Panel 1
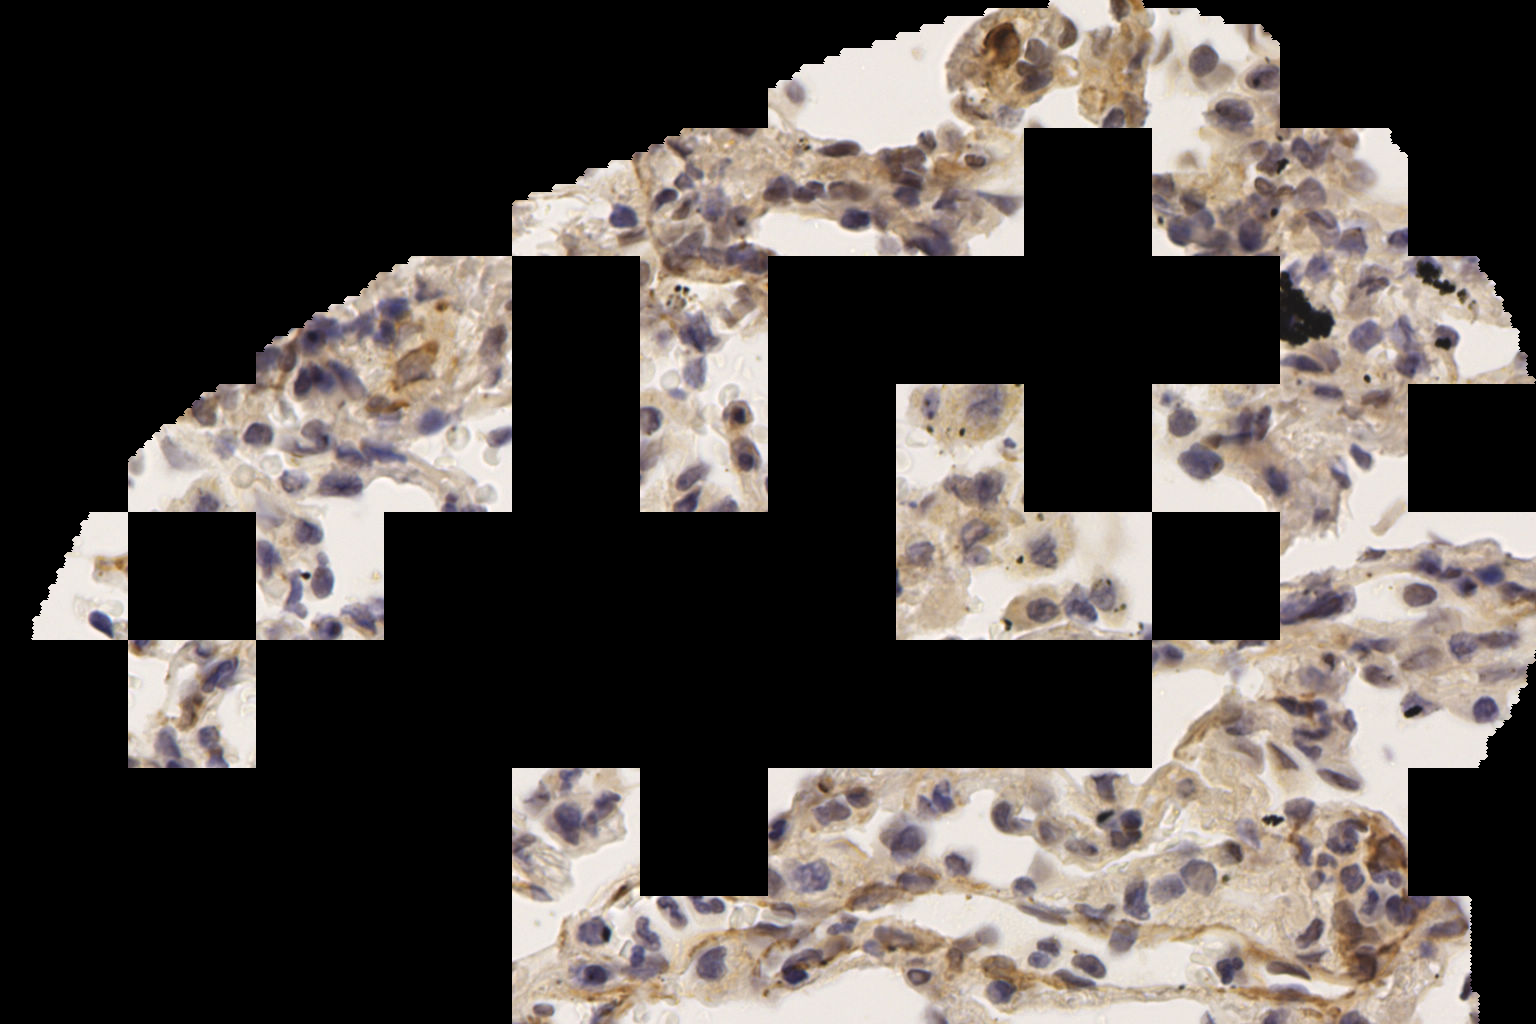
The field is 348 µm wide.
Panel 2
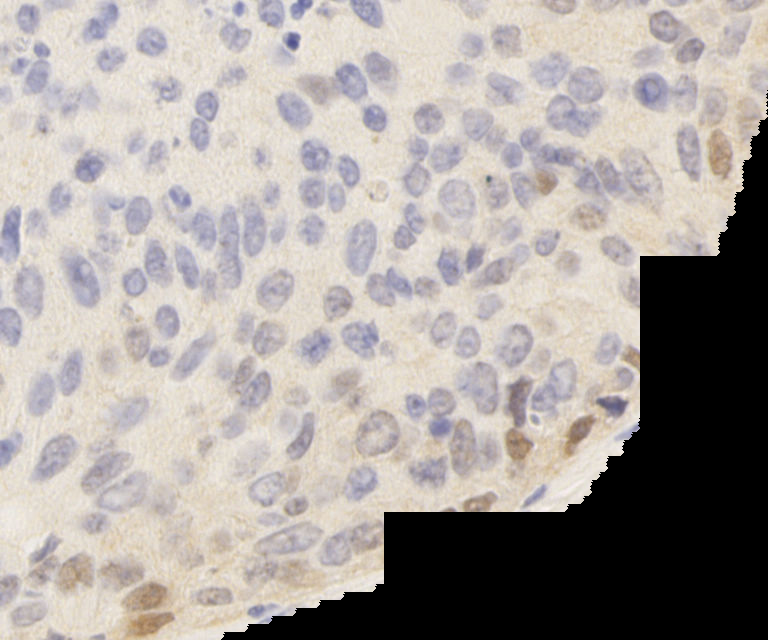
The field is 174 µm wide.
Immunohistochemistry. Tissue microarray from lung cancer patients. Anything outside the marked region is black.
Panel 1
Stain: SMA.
{"tissue": "alveoli"}
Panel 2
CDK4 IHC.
{"tissue": "tumor"}